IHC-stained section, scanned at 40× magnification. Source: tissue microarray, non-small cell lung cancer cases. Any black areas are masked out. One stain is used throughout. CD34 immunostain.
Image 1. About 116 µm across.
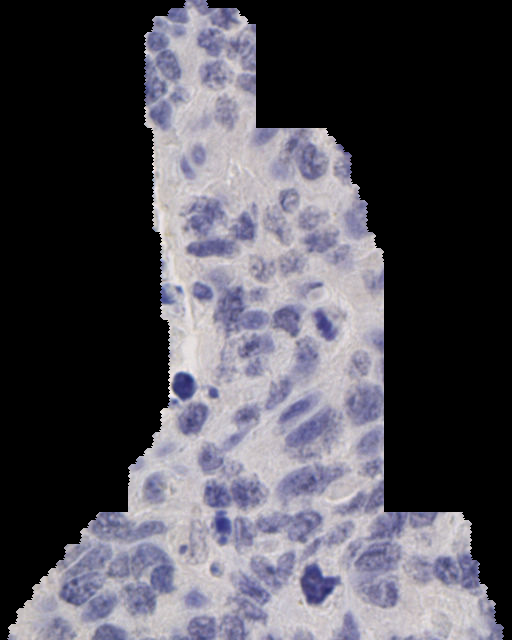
The field consists mainly of tumor tissue.
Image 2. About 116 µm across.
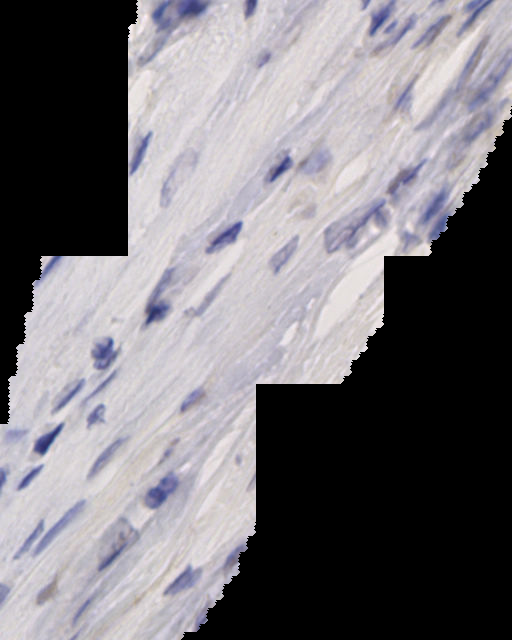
The field consists mainly of stroma.
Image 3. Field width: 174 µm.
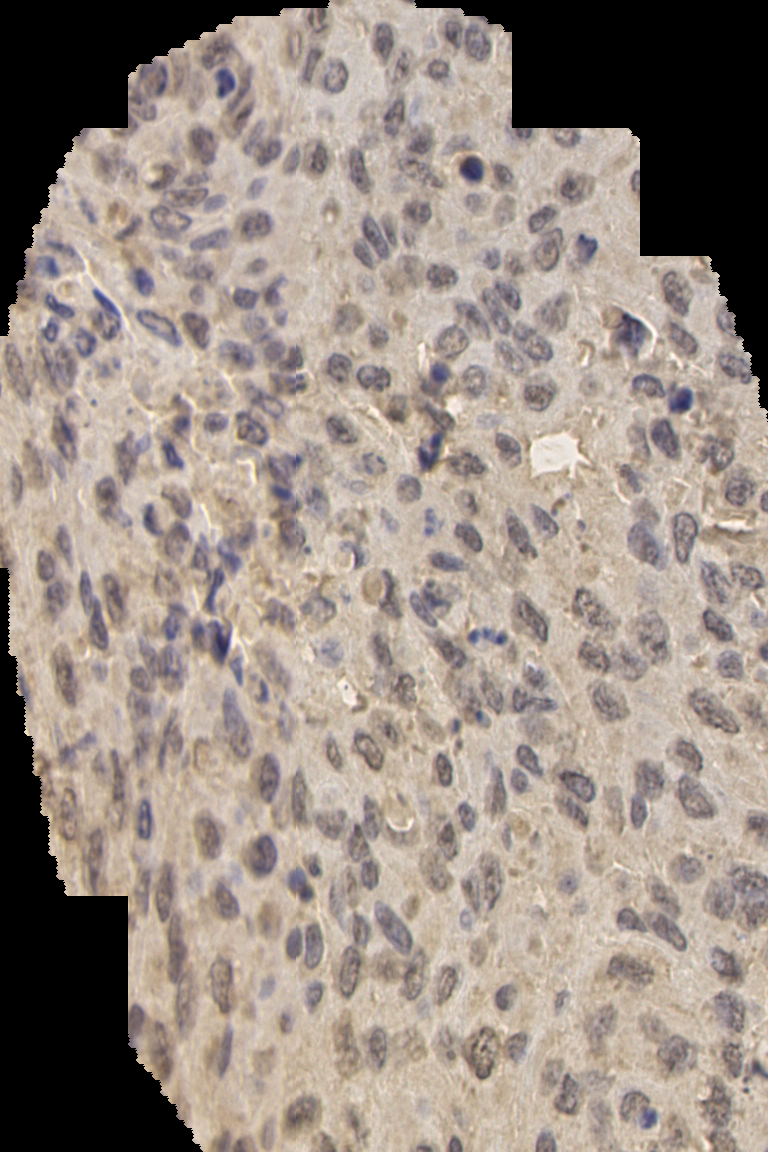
Tumor tissue.